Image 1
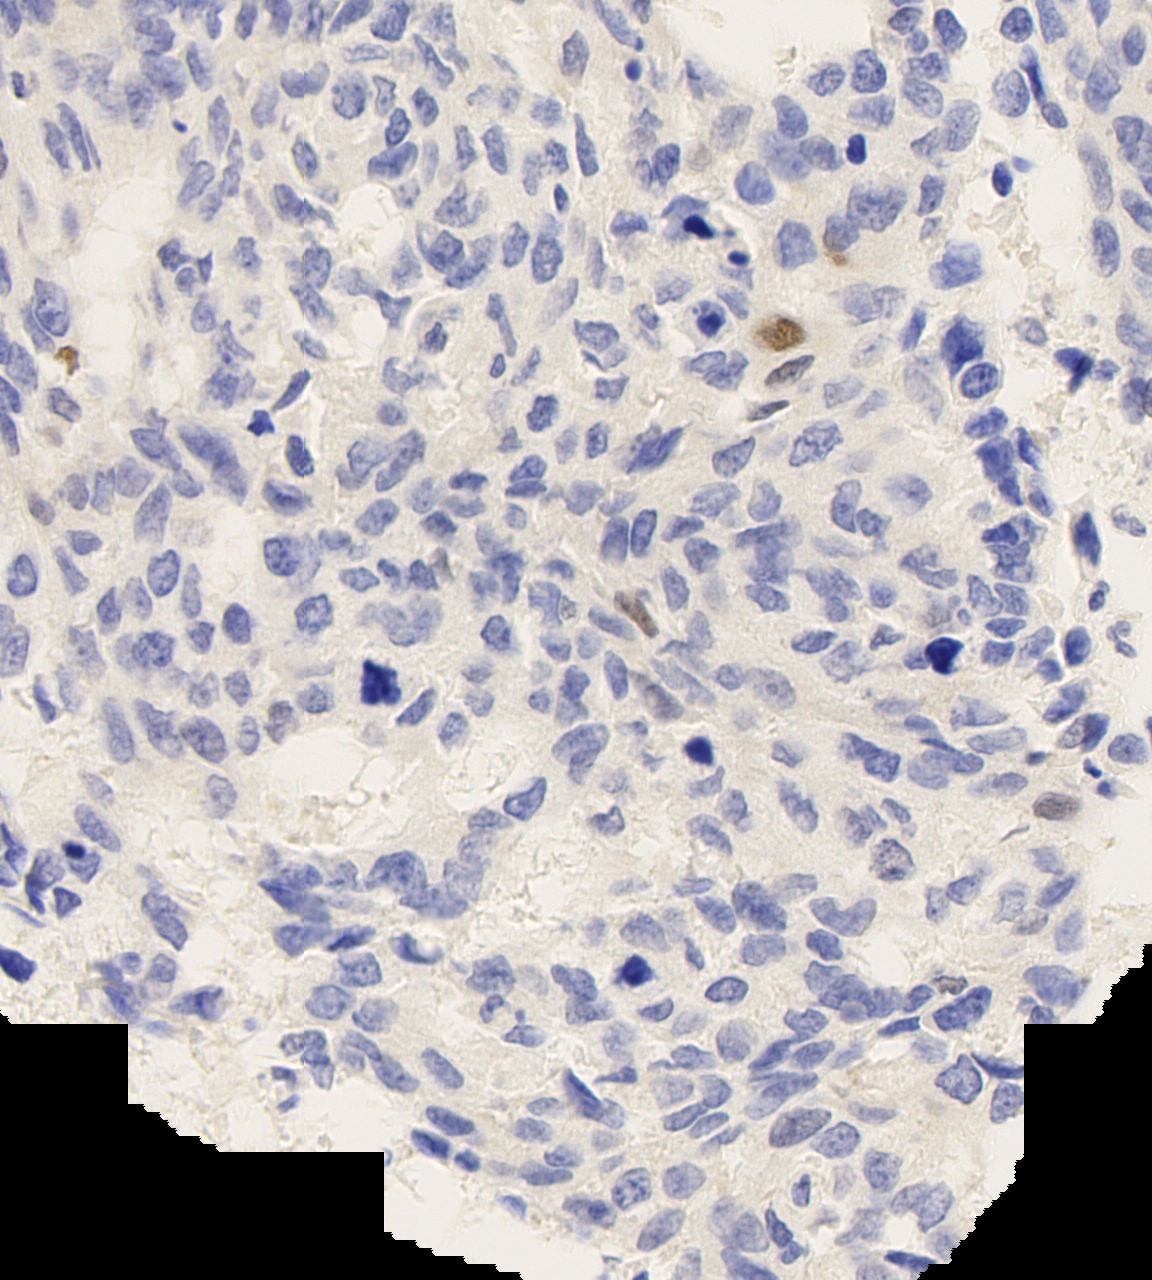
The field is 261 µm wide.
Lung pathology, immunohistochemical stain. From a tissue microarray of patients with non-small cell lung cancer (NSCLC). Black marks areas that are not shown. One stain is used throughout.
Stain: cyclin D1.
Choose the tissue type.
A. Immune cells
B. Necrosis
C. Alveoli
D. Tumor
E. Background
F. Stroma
D. Tumor
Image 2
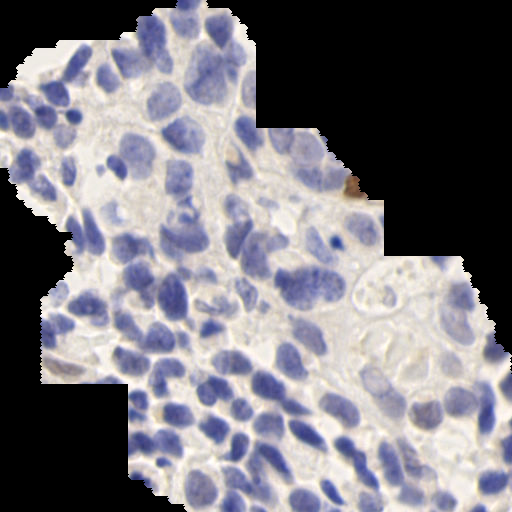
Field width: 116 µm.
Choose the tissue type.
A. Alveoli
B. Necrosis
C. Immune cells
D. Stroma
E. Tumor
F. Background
E. Tumor